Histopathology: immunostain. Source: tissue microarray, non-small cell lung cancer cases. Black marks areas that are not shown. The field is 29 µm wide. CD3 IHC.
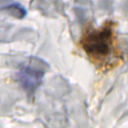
The region was marked as alveolar tissue.